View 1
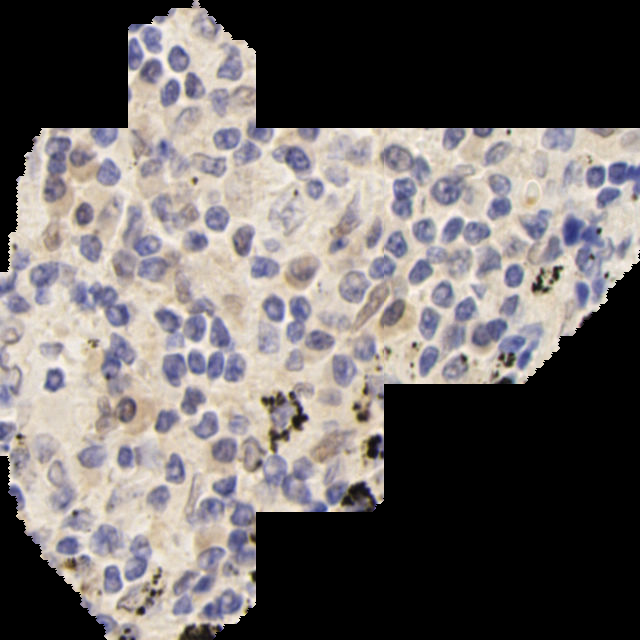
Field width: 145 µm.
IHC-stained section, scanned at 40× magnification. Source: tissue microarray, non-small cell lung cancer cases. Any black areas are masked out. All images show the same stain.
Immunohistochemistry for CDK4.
This field shows immune cells.
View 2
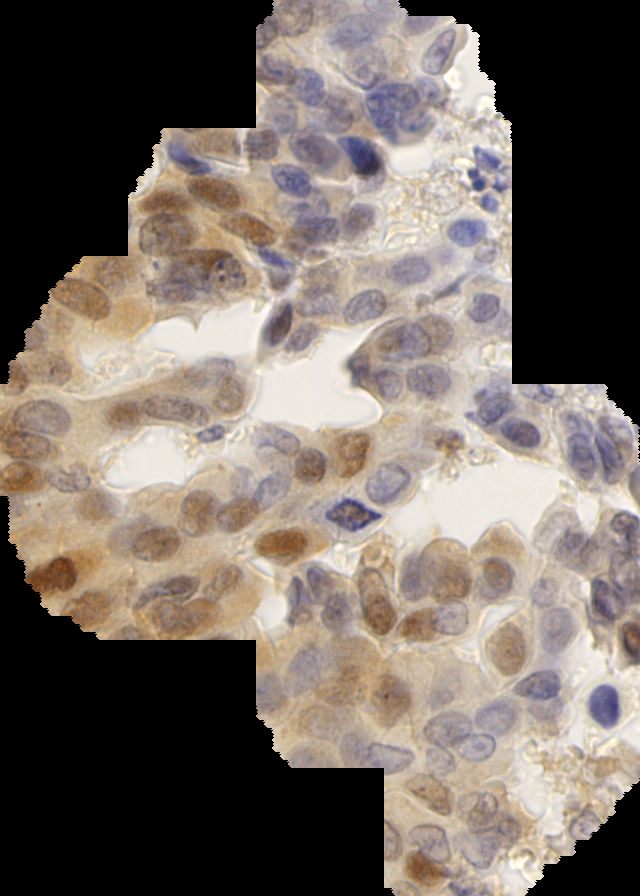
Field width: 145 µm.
This field shows tumor.